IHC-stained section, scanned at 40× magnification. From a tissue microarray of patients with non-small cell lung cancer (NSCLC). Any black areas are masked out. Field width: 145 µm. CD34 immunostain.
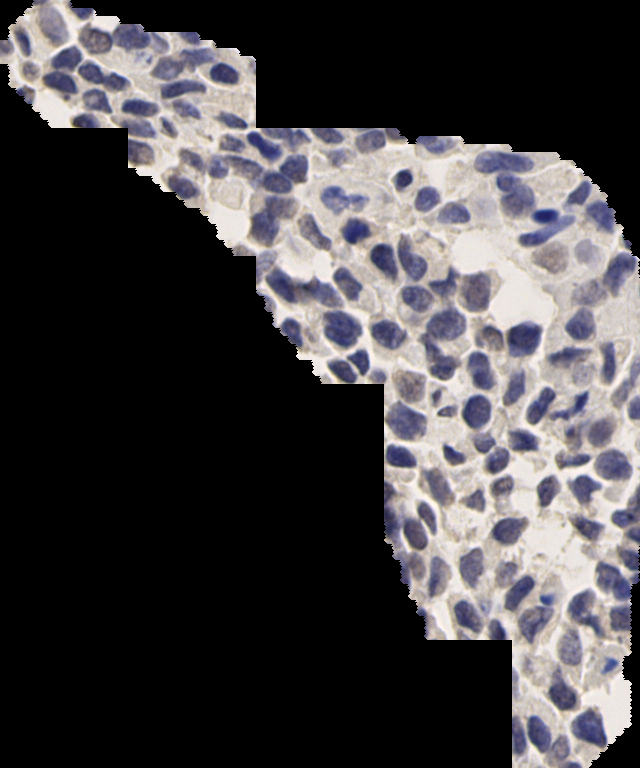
Tissue: tumor